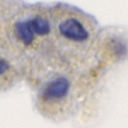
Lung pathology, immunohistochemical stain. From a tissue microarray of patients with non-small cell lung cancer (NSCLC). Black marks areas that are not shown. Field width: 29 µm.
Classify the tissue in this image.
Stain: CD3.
Alveoli.